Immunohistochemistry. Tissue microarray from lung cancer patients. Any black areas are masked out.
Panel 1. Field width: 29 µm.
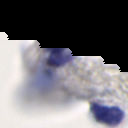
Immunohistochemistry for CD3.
Alveoli.
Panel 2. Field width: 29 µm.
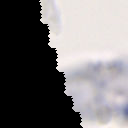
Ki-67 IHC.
This field shows alveoli.